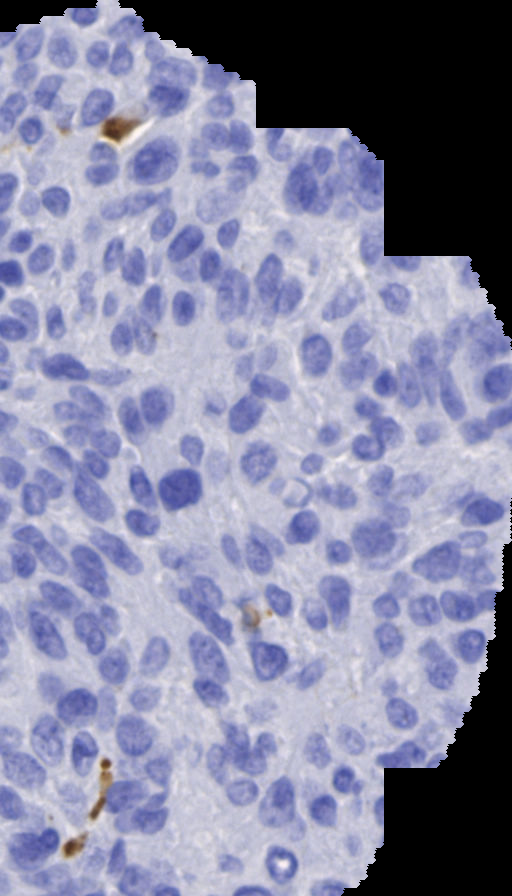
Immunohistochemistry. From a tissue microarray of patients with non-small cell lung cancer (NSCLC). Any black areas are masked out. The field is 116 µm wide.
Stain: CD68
Tissue: tumor